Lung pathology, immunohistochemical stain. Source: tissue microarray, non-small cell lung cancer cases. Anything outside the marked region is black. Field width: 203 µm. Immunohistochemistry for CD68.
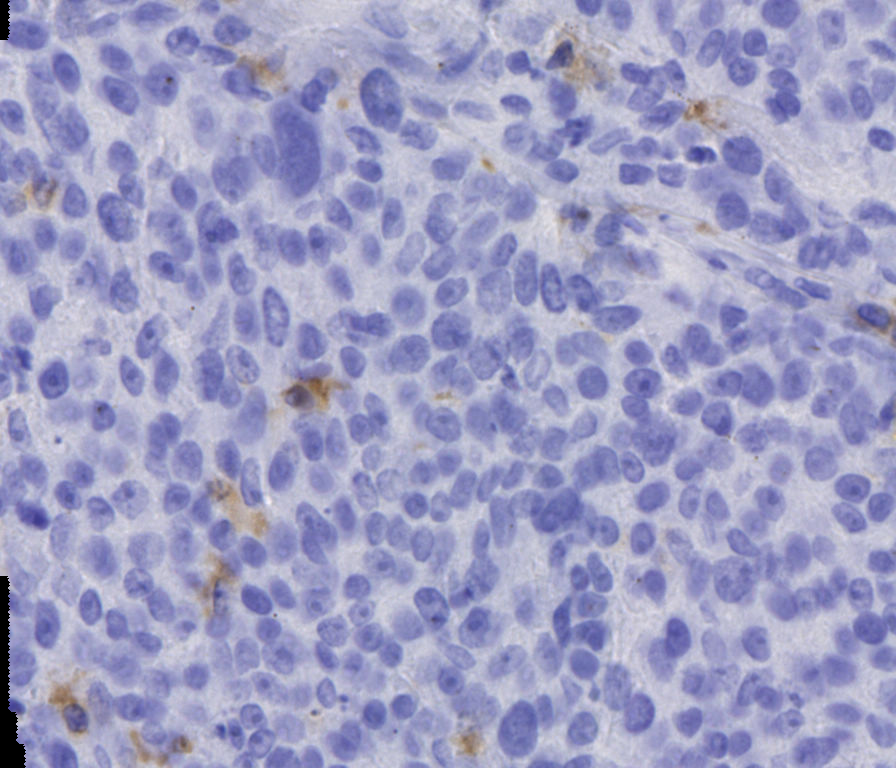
The field consists mainly of tumor.